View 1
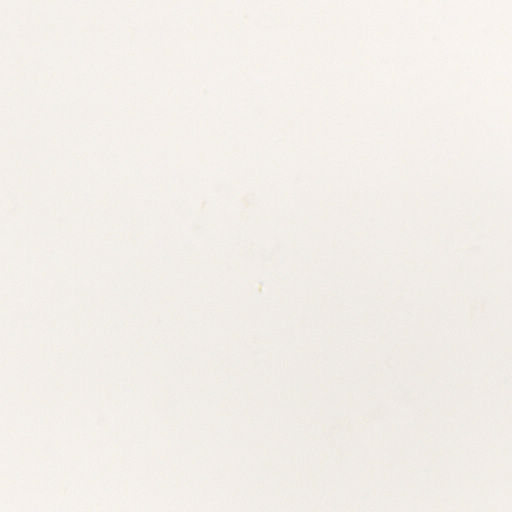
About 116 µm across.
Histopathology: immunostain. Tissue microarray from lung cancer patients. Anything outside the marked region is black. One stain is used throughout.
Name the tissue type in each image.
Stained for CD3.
Background.
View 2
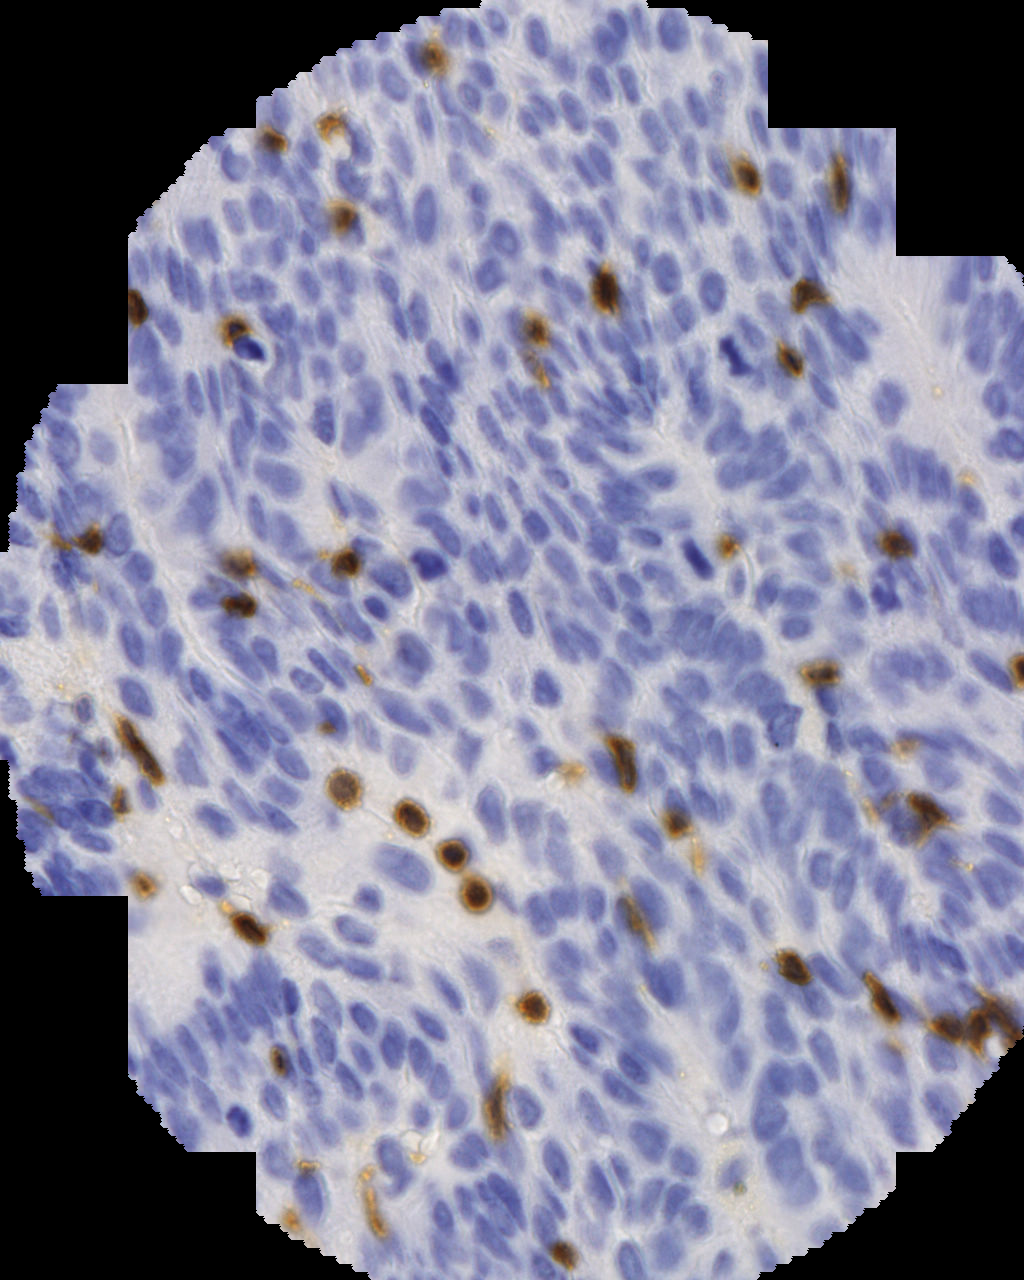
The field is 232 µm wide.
Tumor tissue.
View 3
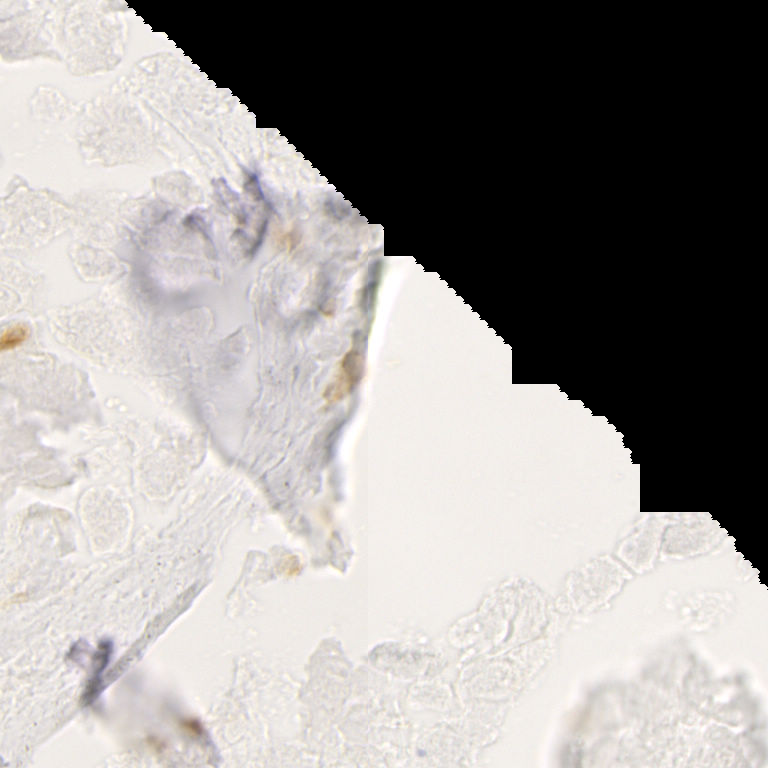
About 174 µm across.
Necrotic tissue.
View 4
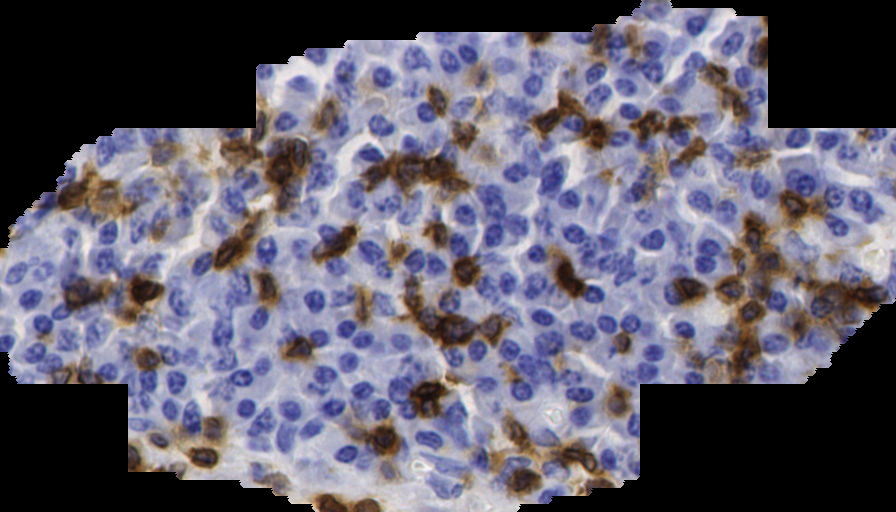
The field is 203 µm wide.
Immune cells.